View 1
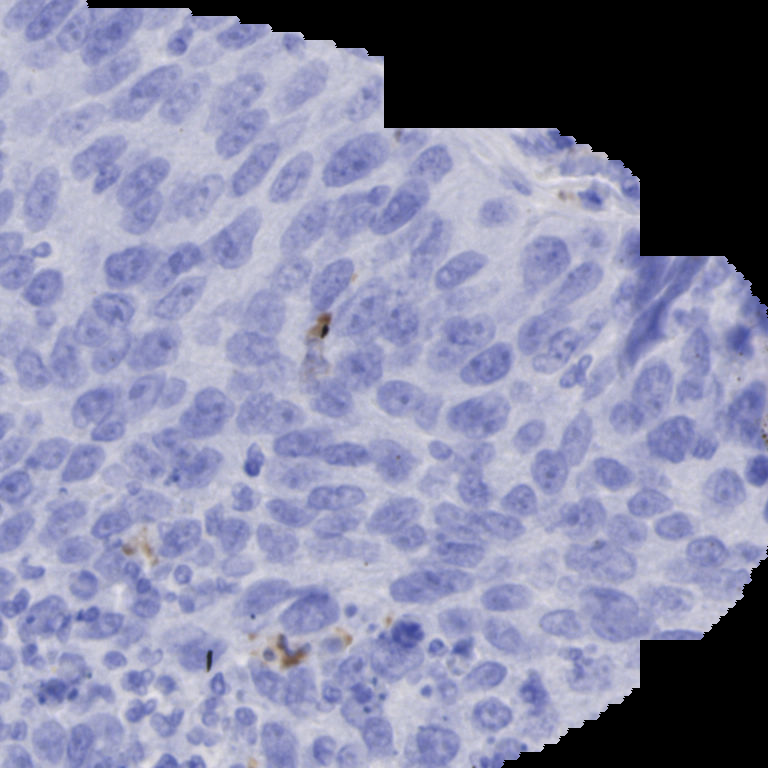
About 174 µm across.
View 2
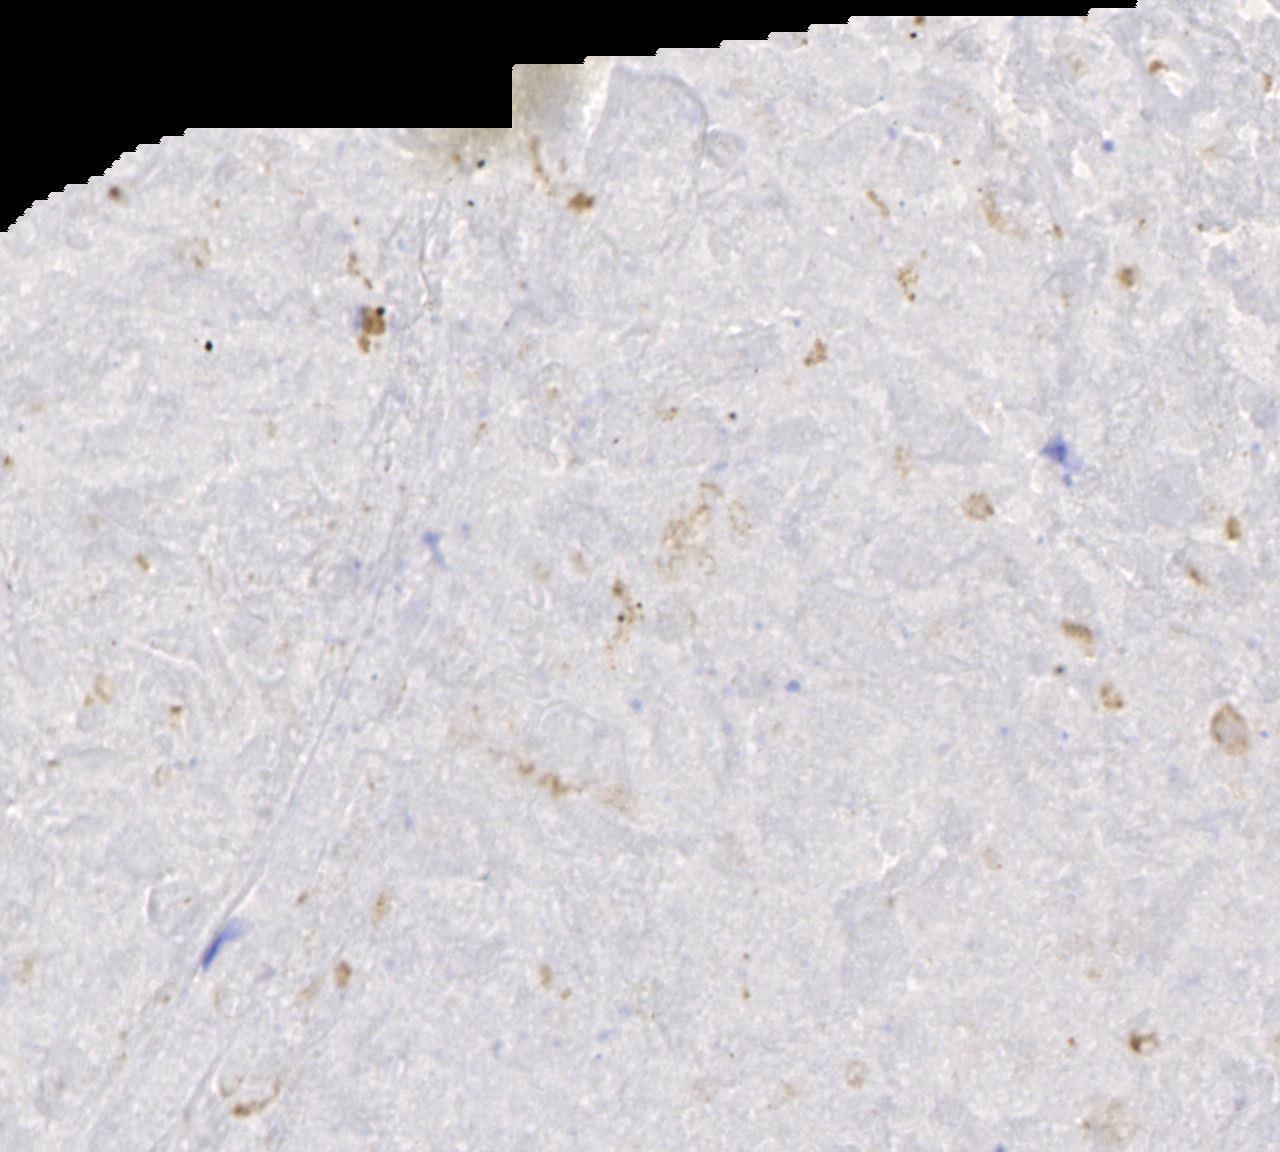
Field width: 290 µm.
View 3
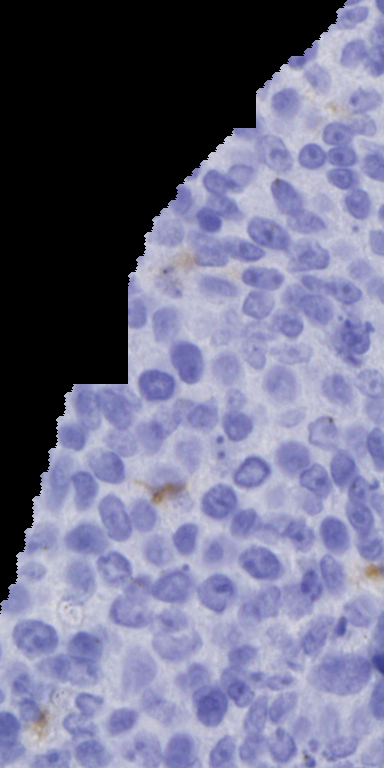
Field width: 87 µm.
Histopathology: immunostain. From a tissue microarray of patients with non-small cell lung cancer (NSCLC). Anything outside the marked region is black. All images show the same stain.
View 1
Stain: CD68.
This field shows tumor tissue.
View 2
This field shows necrosis.
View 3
Tissue type: tumor tissue.